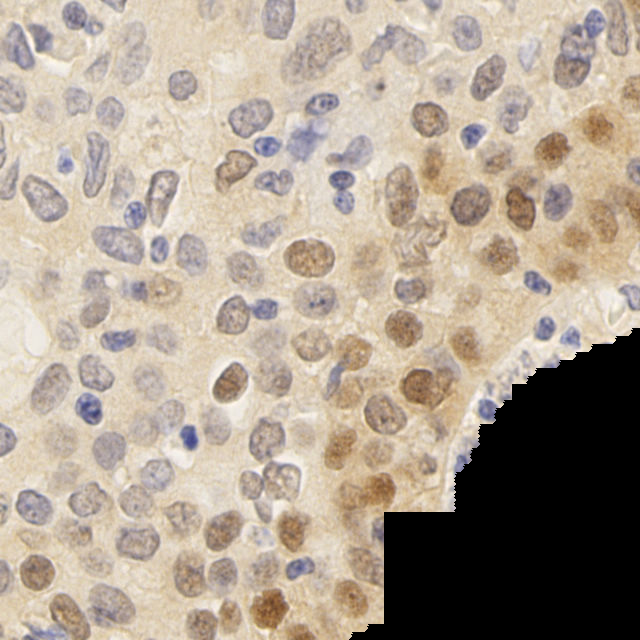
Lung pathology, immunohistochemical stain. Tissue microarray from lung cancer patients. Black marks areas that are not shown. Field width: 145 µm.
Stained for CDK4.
Tissue type: tumor cells.